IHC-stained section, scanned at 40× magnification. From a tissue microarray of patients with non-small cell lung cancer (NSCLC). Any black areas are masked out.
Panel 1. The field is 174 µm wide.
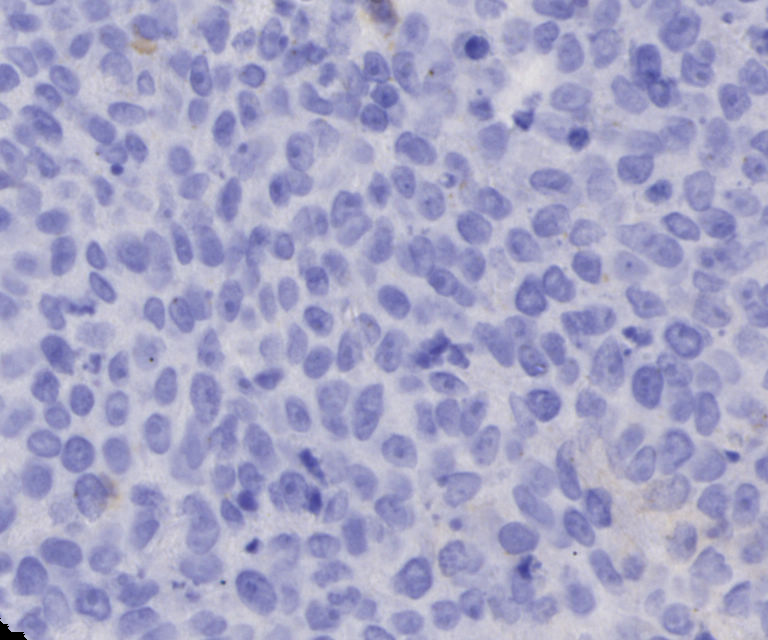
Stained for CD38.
{"tissue": "tumor"}
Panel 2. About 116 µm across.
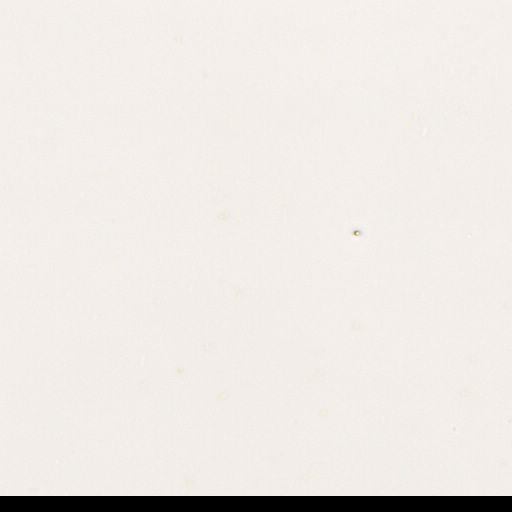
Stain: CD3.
{"tissue": "background"}